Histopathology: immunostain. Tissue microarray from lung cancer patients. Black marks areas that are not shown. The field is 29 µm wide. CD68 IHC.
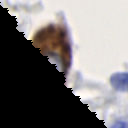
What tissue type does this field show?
Alveoli.